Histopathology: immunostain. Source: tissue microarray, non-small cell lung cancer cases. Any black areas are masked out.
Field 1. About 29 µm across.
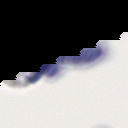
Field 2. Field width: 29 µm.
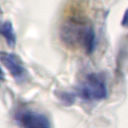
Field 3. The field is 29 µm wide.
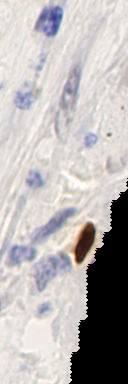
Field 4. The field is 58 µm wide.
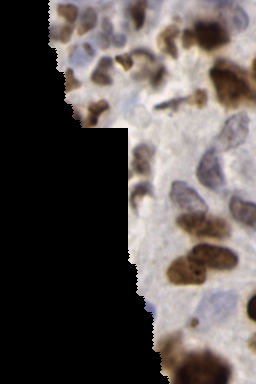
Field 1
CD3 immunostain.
{"tissue": "alveoli"}
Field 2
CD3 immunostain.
{"tissue": "alveoli"}
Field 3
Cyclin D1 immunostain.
{"tissue": "stroma"}
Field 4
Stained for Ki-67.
{"tissue": "tumor"}